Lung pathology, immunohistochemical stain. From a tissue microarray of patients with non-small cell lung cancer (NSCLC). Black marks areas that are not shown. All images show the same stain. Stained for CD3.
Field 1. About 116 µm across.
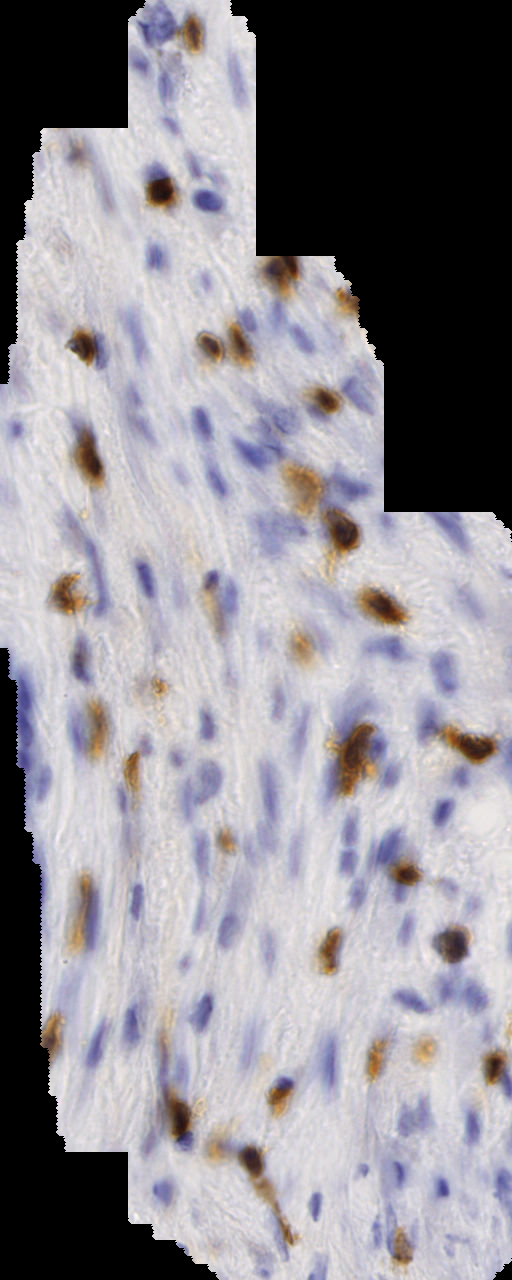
This field shows stromal tissue.
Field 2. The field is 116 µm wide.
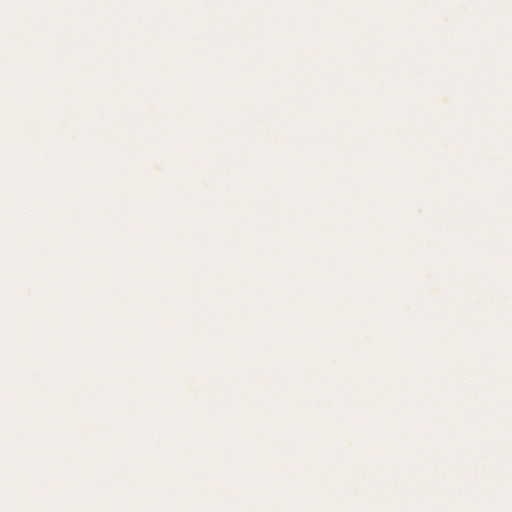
Labeled "background".